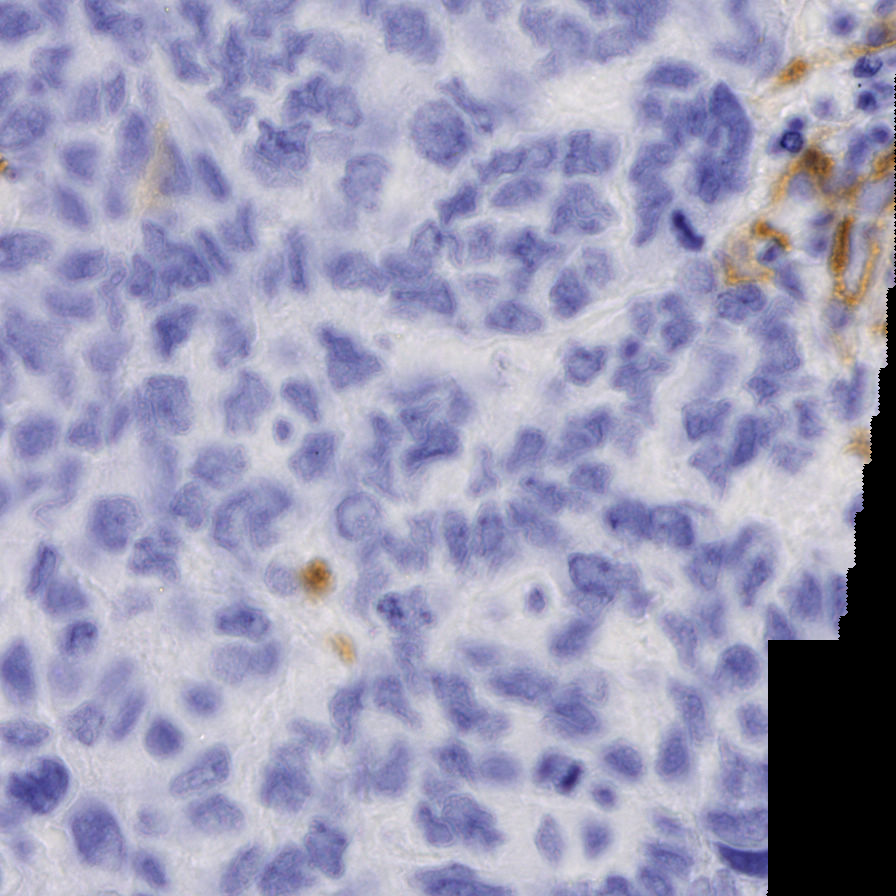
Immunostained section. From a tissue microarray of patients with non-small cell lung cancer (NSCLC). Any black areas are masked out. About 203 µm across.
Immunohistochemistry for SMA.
Tissue type: tumor cells.